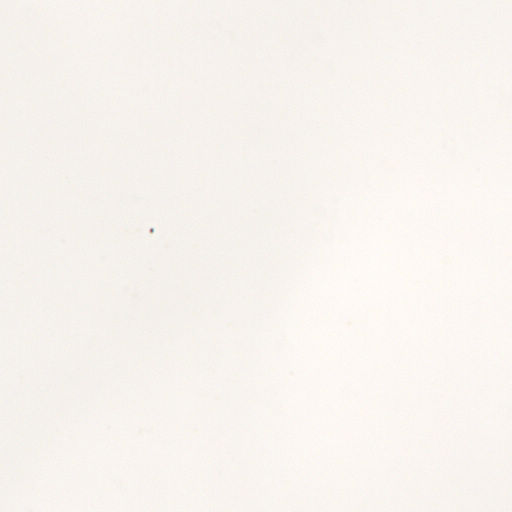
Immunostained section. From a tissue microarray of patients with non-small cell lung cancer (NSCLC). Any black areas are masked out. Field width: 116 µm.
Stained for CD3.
Background.